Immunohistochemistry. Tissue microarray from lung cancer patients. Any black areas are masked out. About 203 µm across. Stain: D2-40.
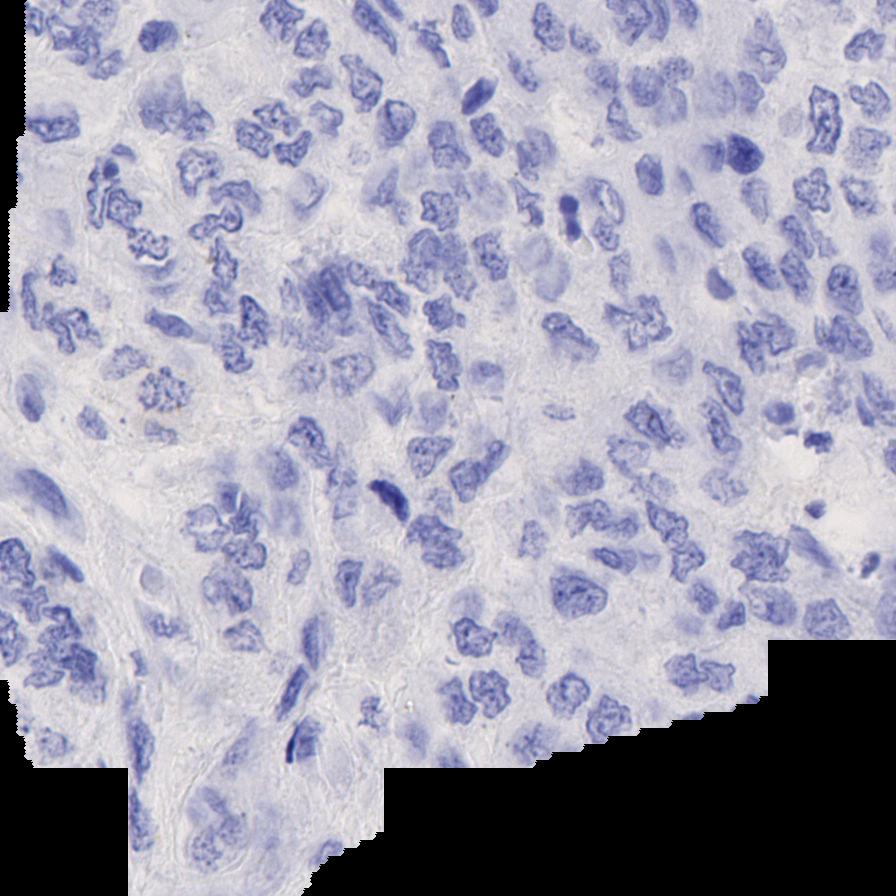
Predominantly tumor tissue.